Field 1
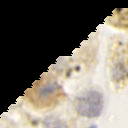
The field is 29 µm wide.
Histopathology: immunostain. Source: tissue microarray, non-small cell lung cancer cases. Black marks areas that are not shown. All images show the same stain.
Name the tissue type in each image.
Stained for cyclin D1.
Alveolar tissue.
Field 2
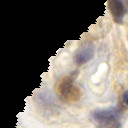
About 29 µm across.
Alveolar tissue.
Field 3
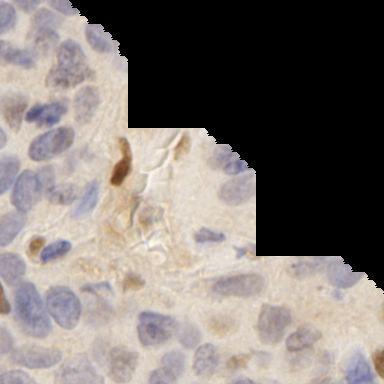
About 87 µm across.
Tumor tissue.
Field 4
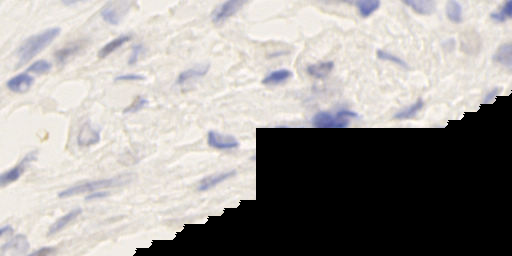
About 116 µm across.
Stroma.